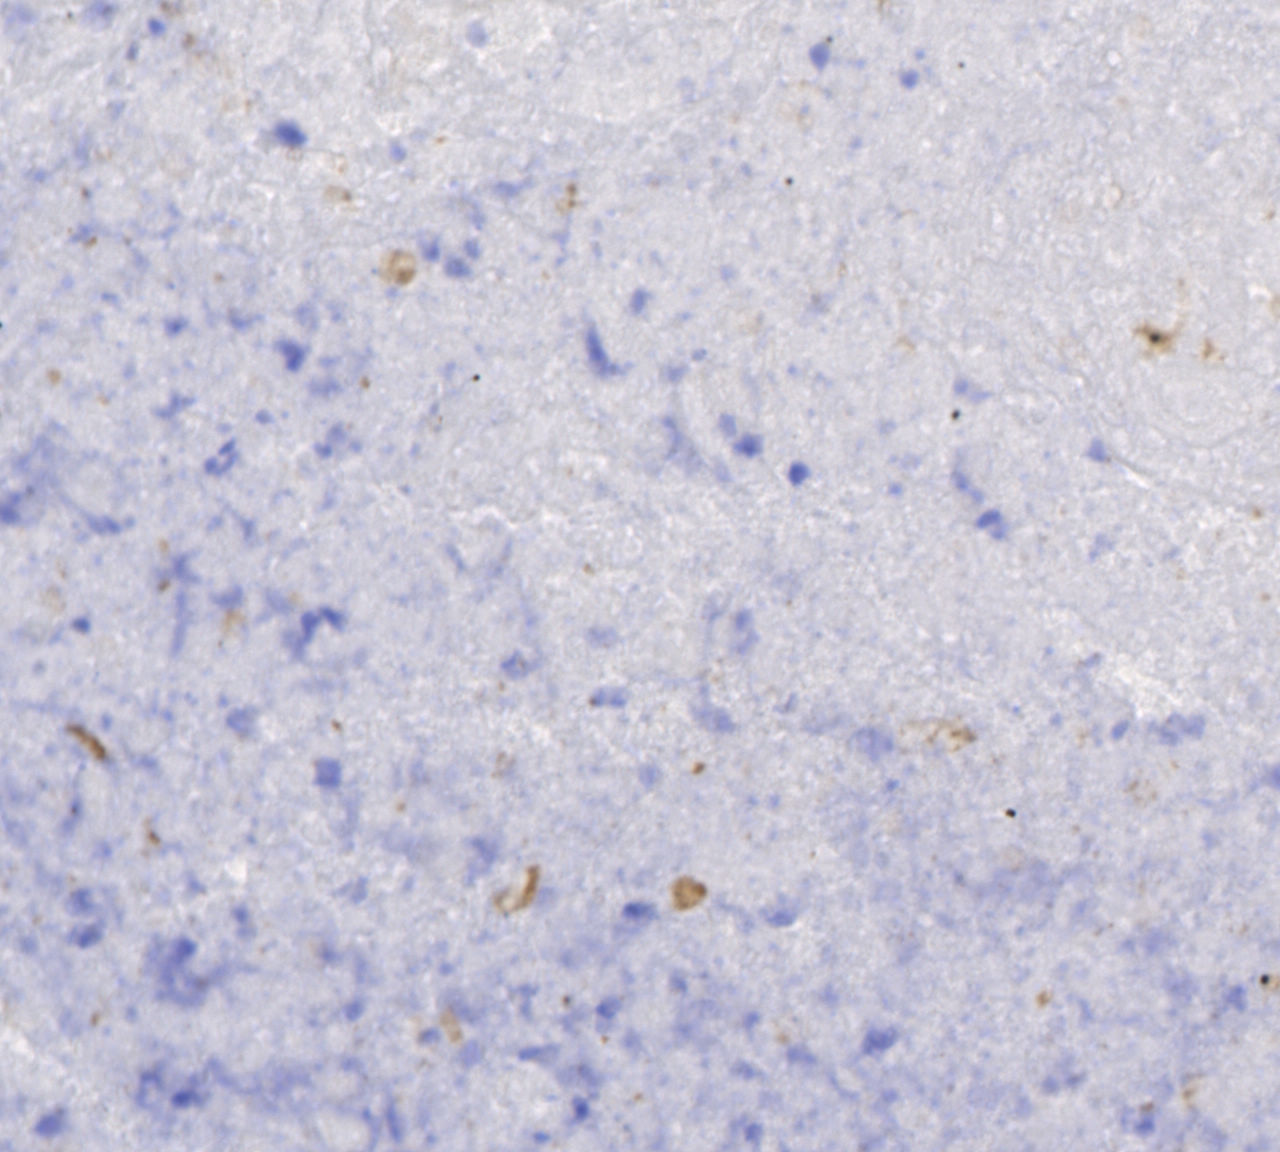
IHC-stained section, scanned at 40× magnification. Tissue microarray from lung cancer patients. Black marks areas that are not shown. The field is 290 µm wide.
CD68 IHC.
This field shows necrosis.